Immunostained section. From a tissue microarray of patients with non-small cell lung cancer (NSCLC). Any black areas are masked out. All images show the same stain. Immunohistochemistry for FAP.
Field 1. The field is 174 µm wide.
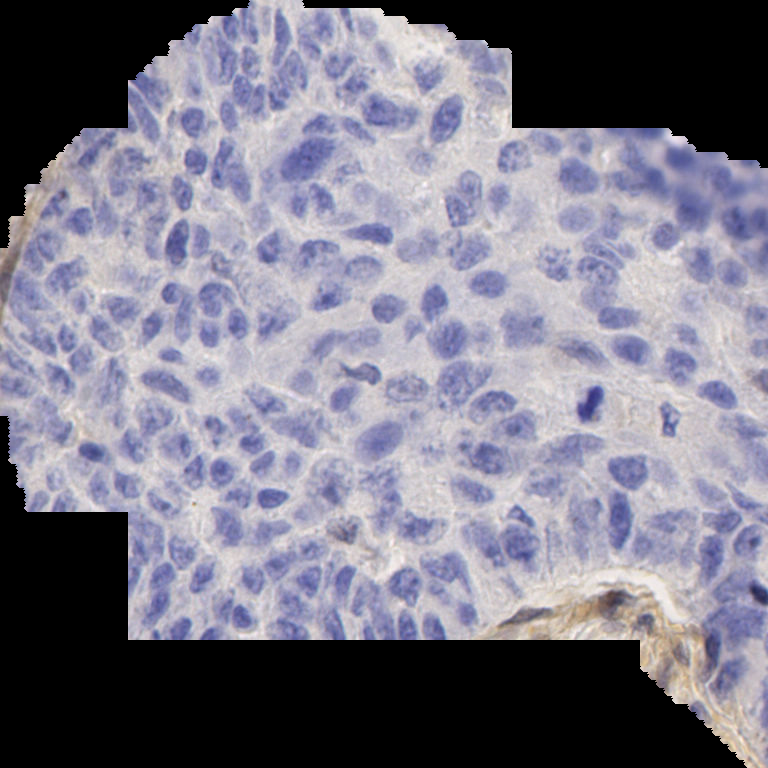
The field consists mainly of tumor tissue.
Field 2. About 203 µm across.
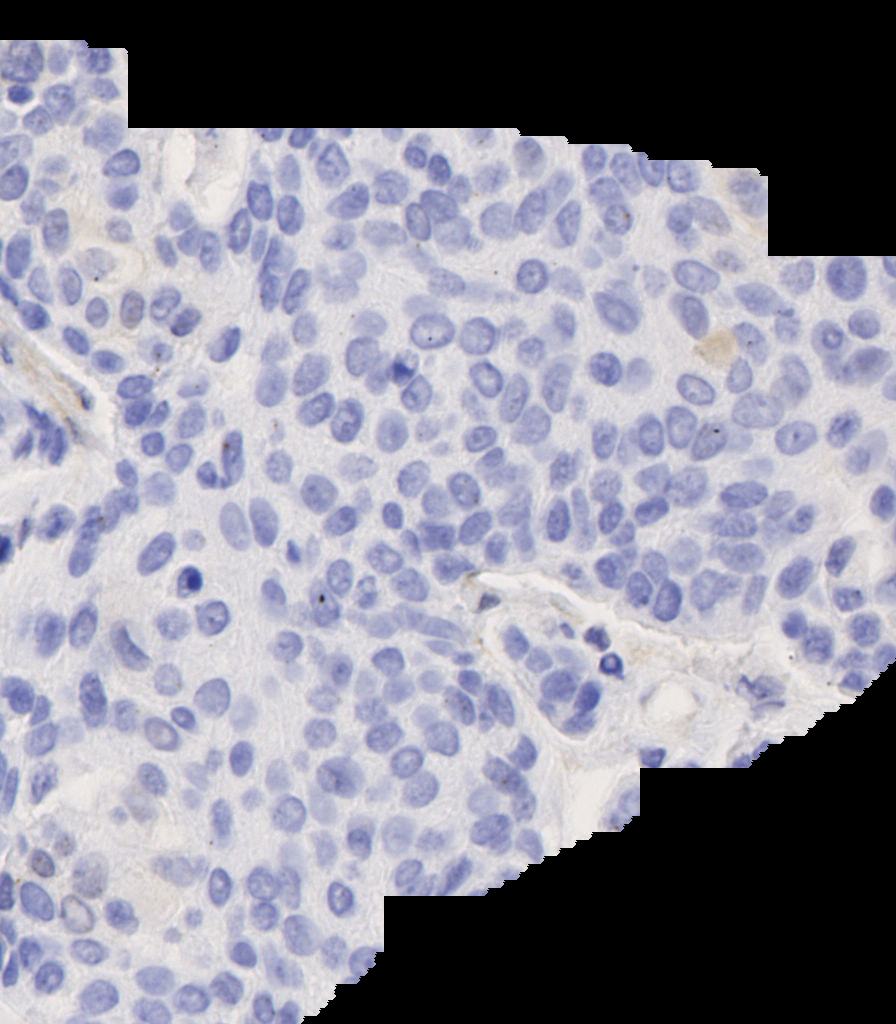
This field shows tumor tissue.
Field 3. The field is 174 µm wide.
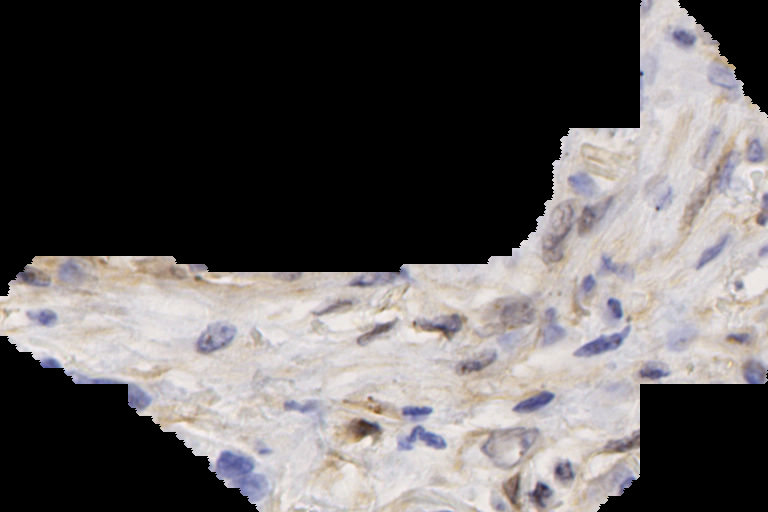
Tissue type: stromal tissue.
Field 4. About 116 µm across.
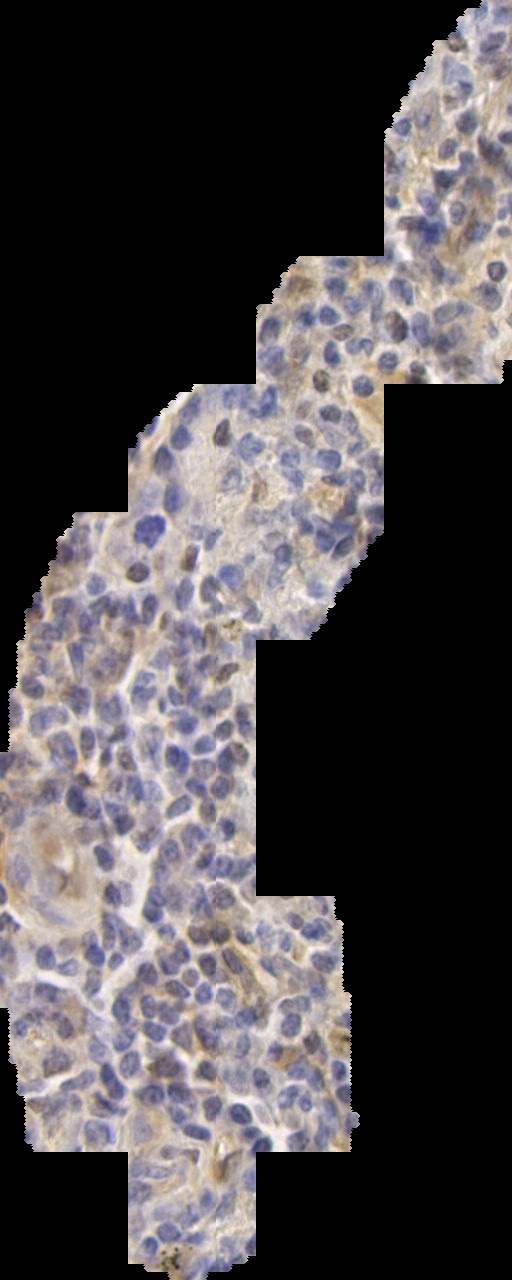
Predominantly immune cells.